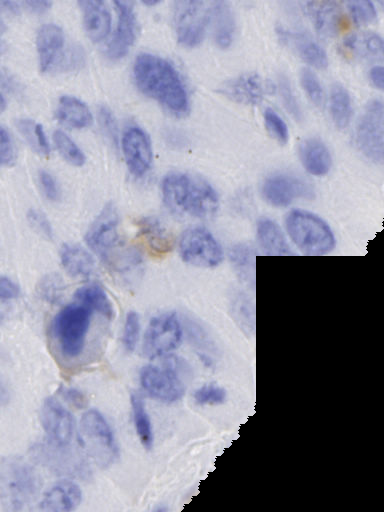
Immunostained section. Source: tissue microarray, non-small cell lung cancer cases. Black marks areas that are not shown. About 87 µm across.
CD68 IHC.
Tumor tissue.